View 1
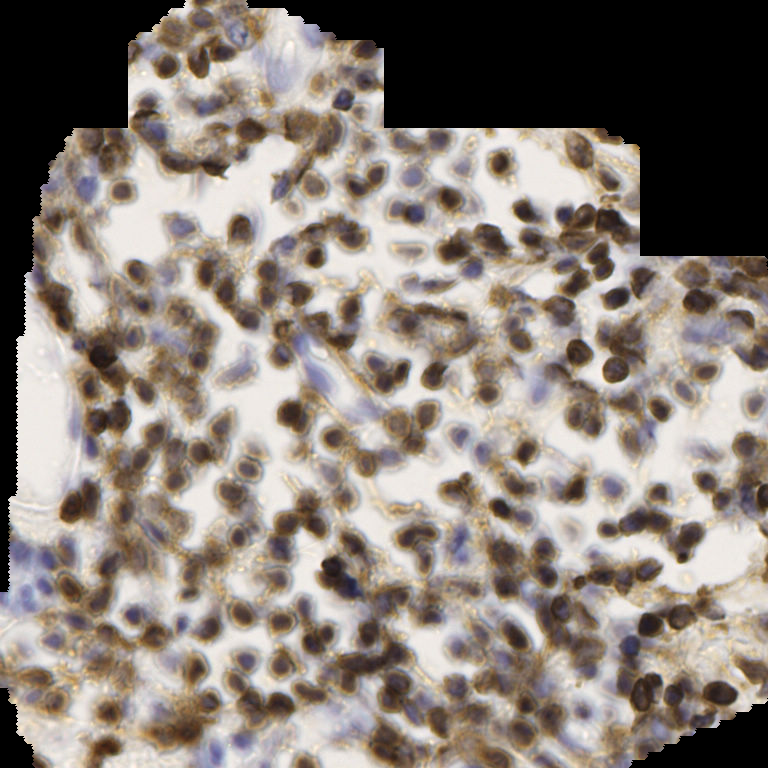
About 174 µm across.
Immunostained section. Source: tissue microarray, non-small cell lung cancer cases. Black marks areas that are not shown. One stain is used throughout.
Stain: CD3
Tissue: immune cells
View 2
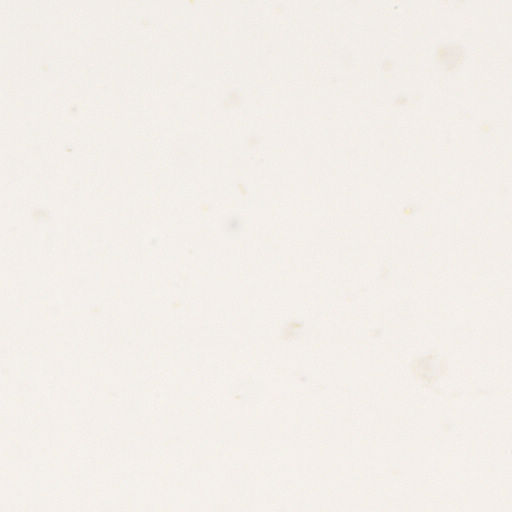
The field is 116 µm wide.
Tissue: background